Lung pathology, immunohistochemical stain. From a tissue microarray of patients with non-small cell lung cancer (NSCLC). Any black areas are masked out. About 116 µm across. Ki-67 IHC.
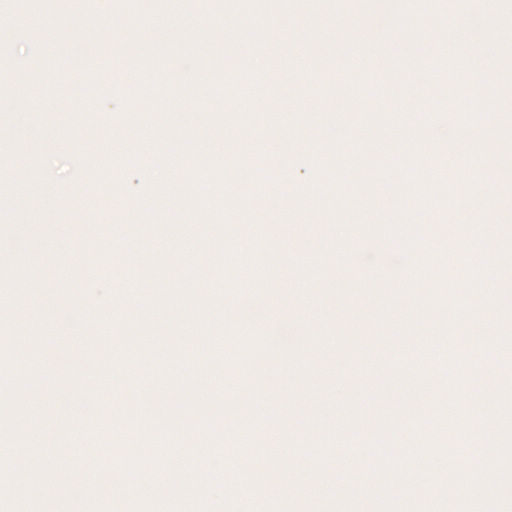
Tissue type: background.